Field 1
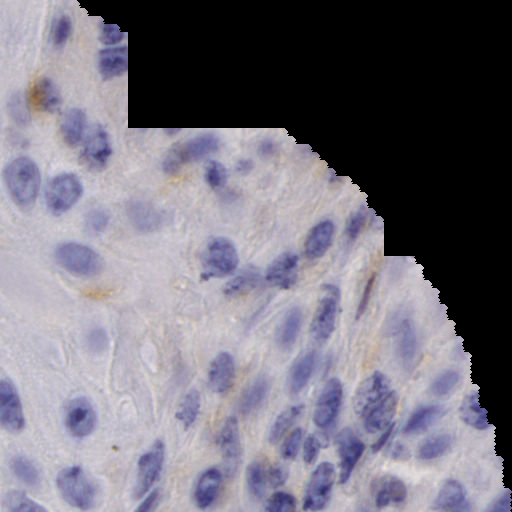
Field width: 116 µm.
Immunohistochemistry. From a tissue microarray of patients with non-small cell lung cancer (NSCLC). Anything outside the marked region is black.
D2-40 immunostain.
The field consists mainly of tumor cells.
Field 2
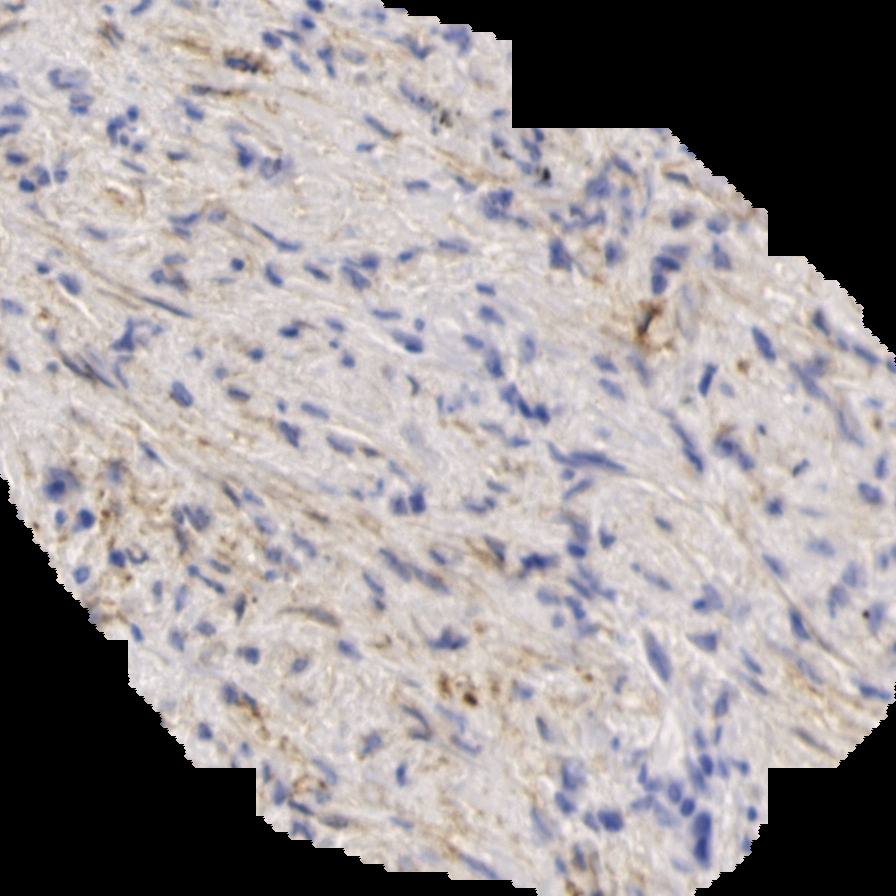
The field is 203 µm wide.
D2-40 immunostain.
This field shows stroma.
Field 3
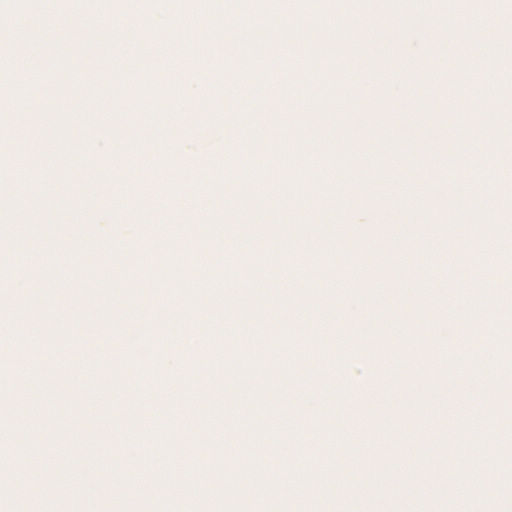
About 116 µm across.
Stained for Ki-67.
Background.
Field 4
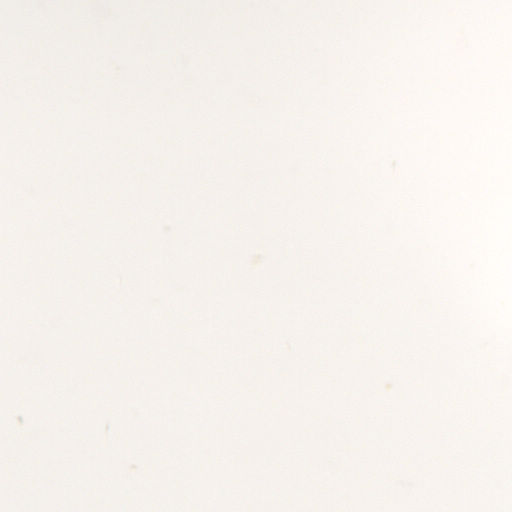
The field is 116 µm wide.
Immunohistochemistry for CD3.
Background.